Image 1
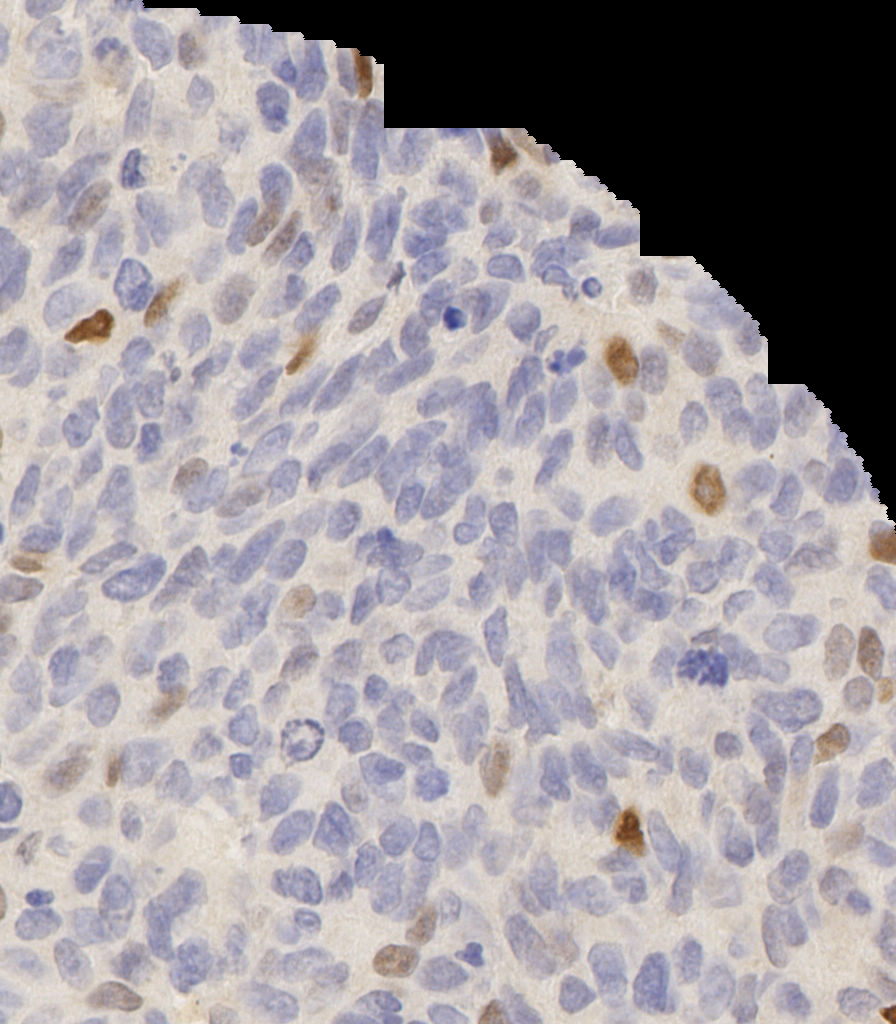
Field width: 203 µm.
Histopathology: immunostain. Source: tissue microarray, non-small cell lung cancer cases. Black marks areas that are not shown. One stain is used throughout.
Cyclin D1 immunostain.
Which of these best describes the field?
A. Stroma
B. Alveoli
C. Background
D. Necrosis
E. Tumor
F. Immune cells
E. Tumor
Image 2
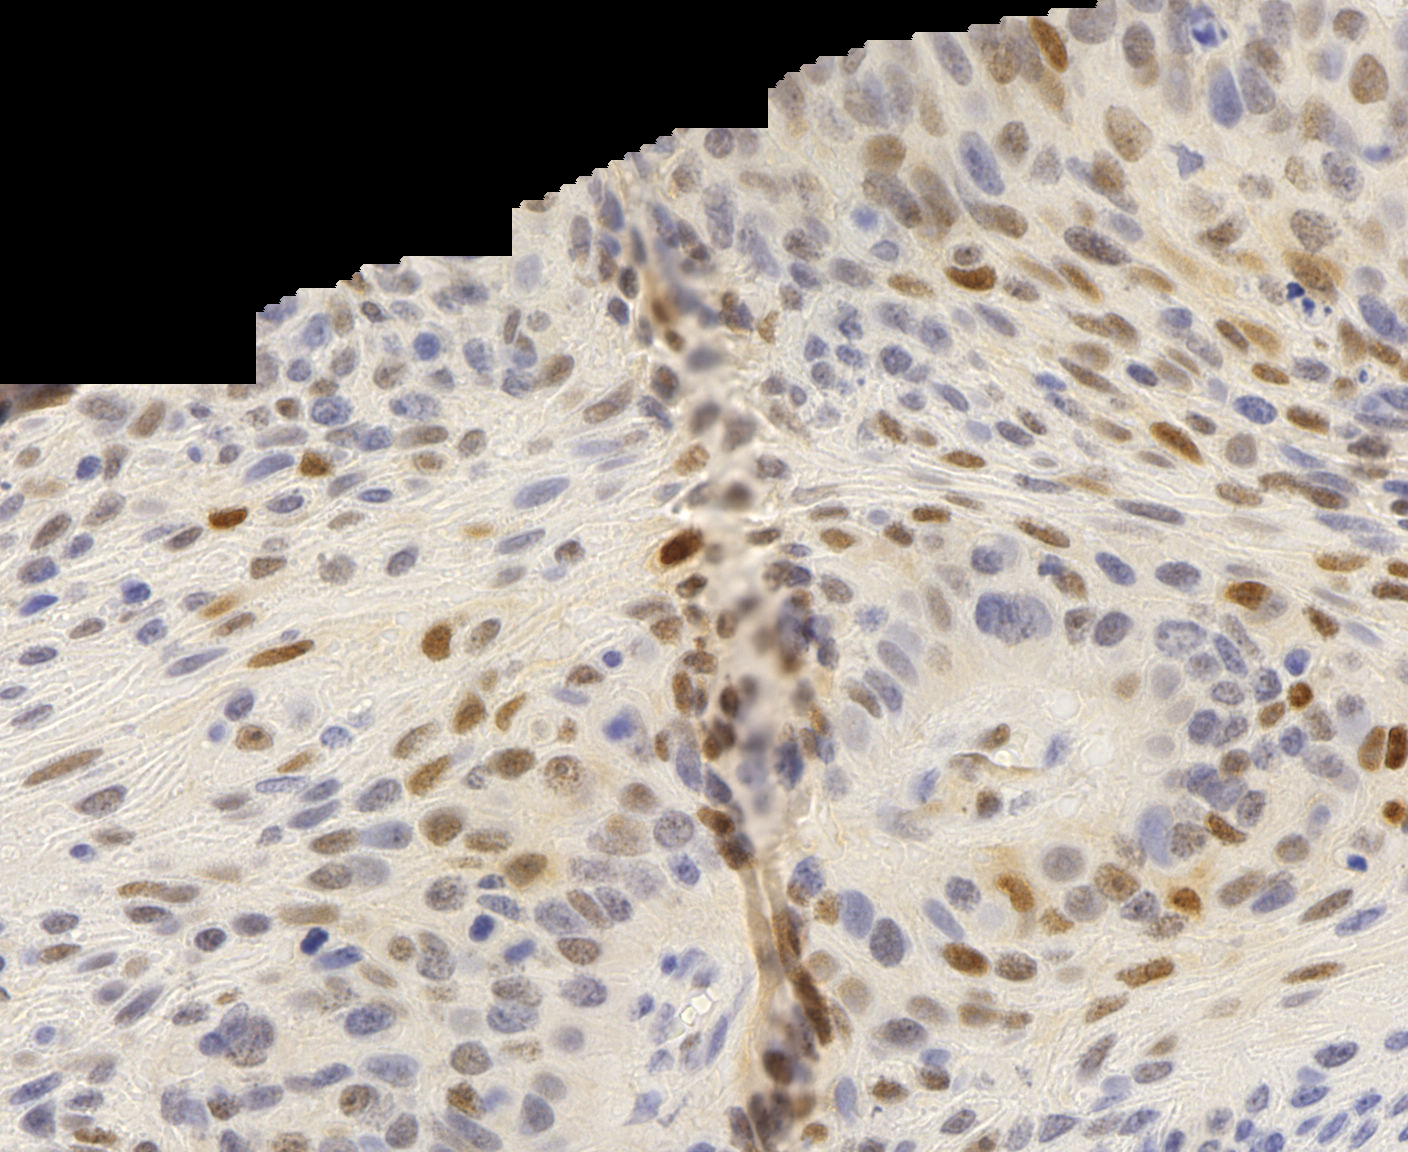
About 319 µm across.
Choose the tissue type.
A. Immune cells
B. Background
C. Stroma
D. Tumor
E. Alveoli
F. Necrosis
D. Tumor